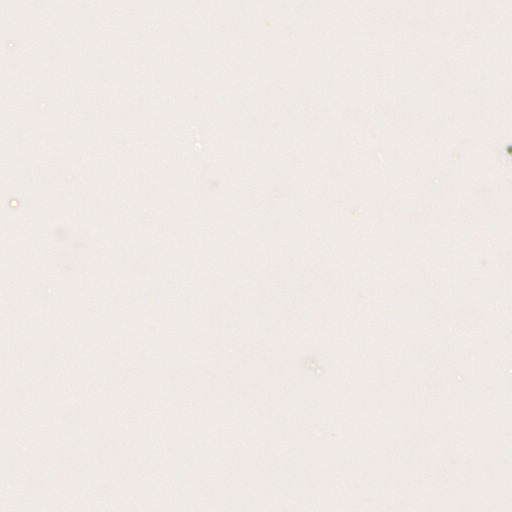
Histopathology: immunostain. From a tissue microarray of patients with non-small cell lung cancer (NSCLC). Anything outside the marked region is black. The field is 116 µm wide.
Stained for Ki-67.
Labeled "background".